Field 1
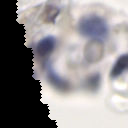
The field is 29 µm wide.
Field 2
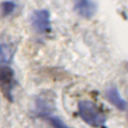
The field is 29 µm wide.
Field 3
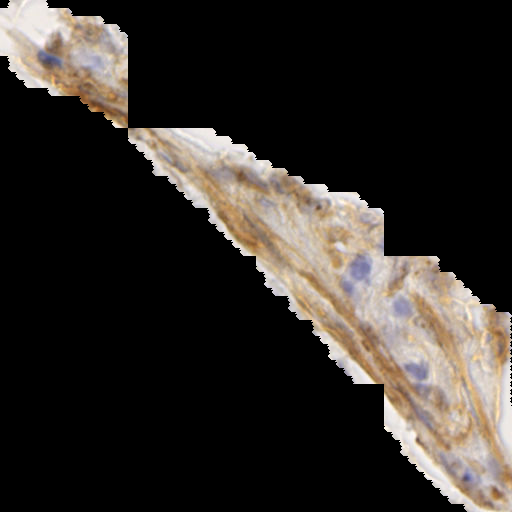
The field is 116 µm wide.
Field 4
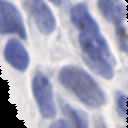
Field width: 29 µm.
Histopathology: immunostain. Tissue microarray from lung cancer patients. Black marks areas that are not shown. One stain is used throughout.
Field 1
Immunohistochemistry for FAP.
The region was marked as alveoli.
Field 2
Alveoli.
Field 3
The region was marked as stromal tissue.
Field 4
Tissue type: tumor tissue.